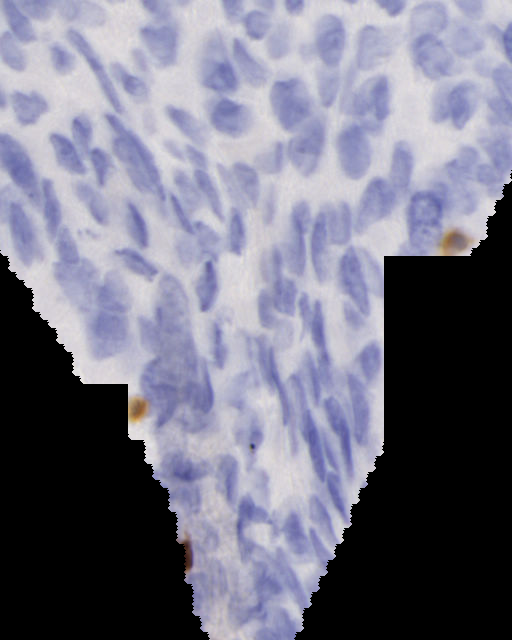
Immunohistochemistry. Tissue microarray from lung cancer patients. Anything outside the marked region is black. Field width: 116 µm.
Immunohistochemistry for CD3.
The region was marked as tumor.